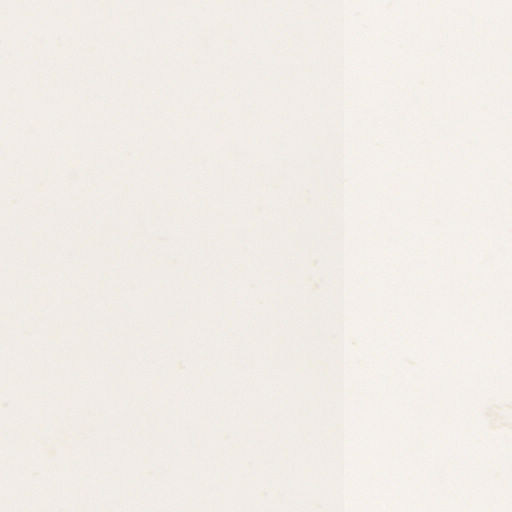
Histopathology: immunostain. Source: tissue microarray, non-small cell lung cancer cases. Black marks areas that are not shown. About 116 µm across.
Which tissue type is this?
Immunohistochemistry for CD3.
Background.